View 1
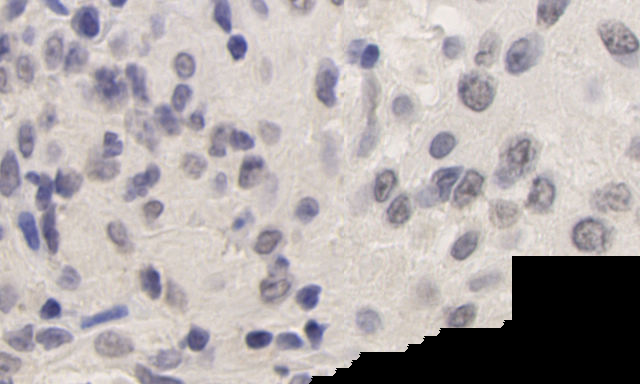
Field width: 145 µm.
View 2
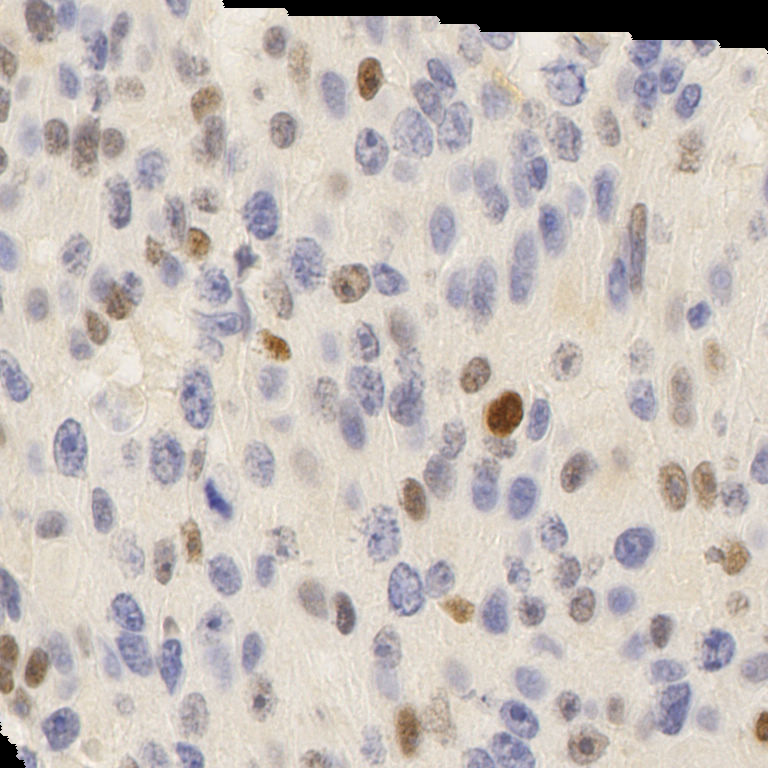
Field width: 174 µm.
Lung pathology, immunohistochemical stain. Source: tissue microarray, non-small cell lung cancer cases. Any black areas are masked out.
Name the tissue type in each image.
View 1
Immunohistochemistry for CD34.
Tumor.
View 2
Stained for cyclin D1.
Tumor.